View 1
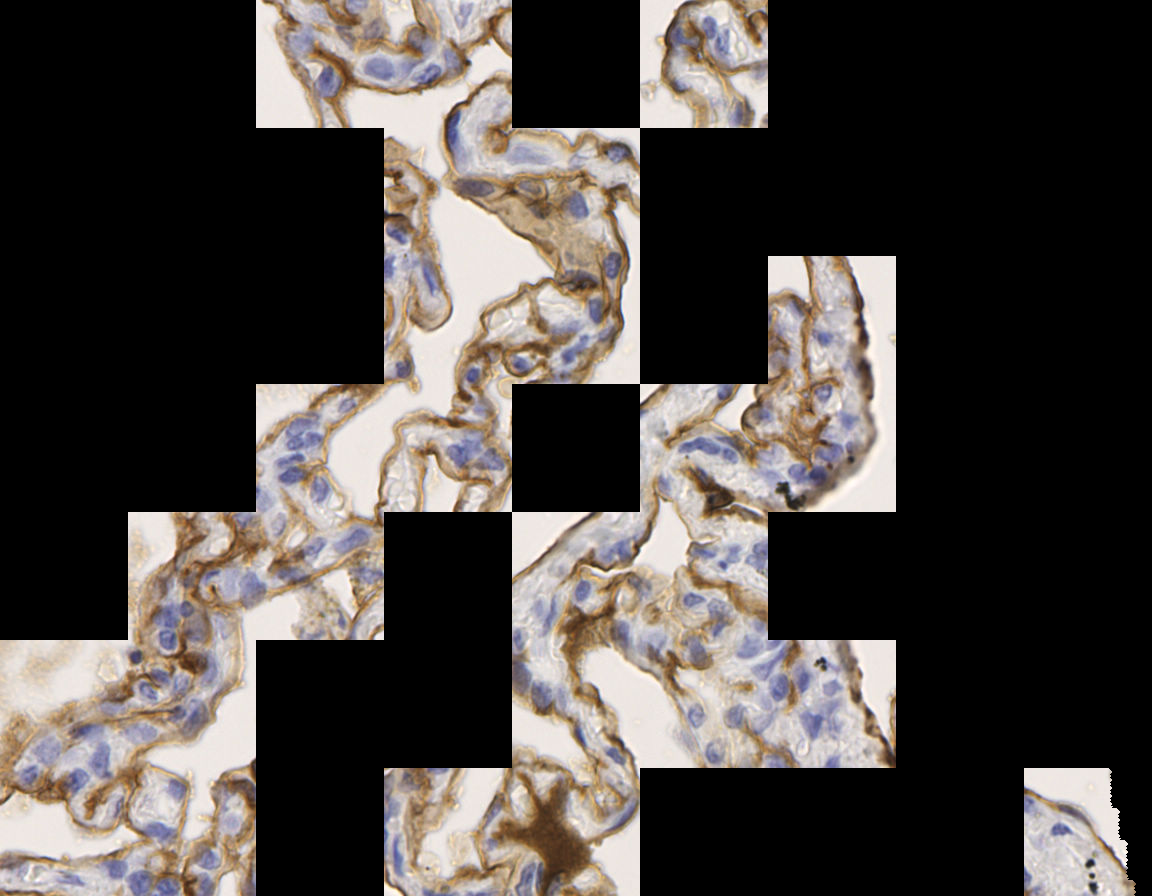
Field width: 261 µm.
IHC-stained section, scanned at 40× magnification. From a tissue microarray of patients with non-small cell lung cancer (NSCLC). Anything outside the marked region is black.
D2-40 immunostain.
The field consists mainly of alveolar tissue.
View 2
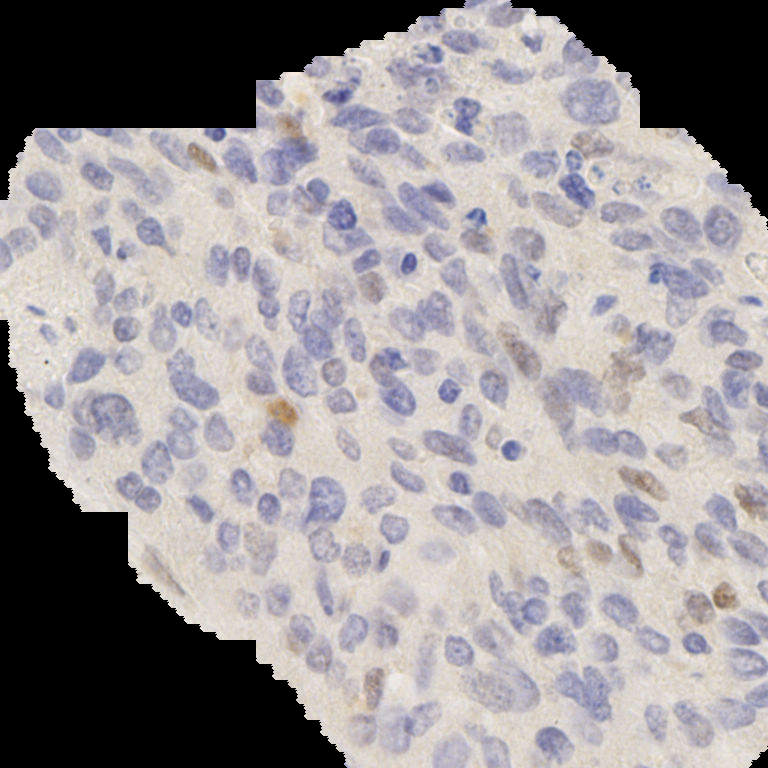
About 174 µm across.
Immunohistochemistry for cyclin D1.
Tumor cells.
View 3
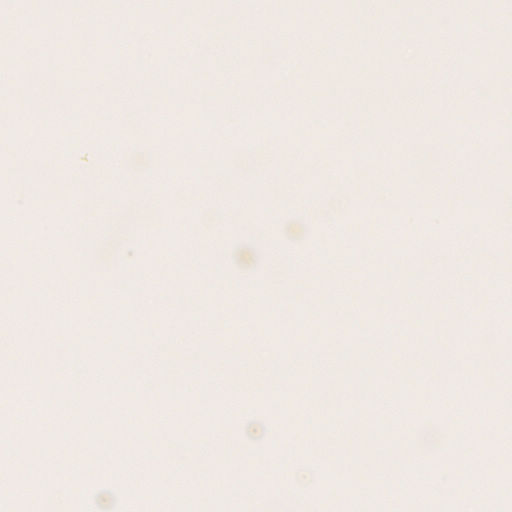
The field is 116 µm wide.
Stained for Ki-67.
Labeled "background".